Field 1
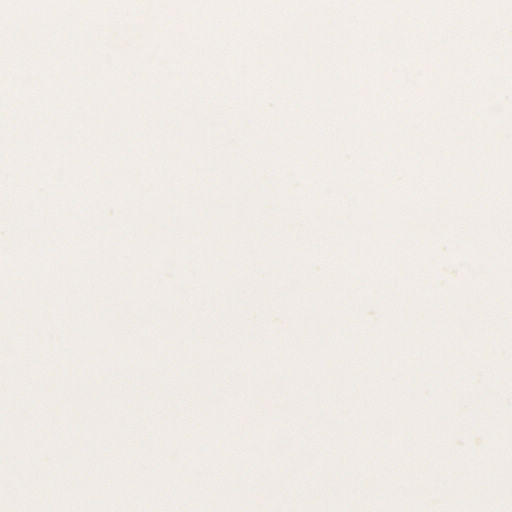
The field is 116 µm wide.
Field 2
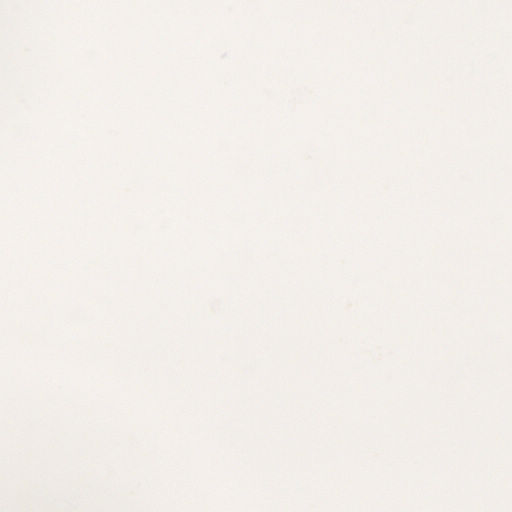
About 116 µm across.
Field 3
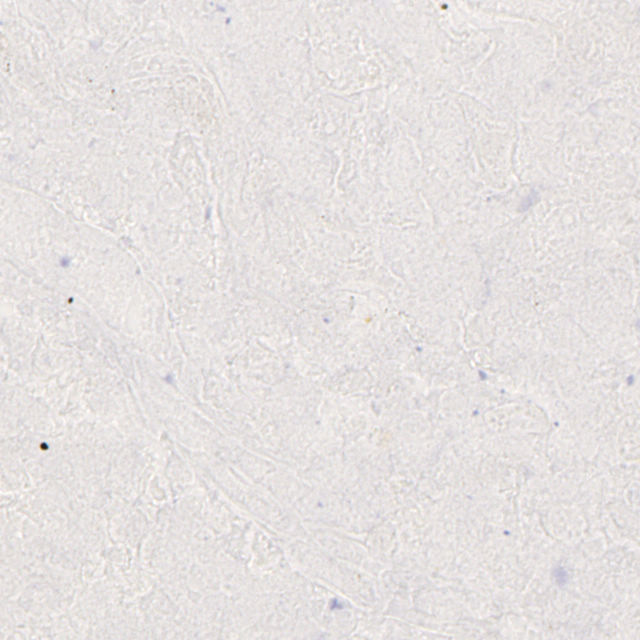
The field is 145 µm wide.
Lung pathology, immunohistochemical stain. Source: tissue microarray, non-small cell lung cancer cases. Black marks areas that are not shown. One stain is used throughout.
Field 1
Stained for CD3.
Labeled "background".
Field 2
Tissue type: background.
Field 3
Predominantly necrosis.